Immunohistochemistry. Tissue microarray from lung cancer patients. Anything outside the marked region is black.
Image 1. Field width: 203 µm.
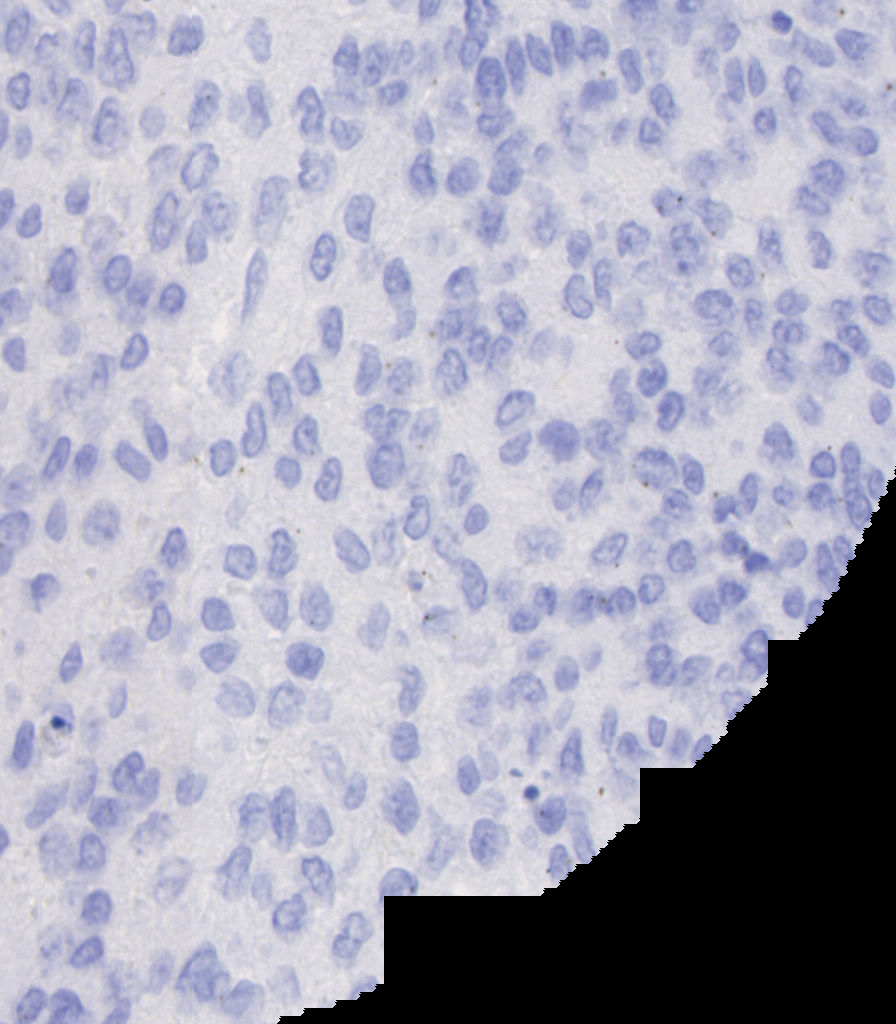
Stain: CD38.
Tissue type: tumor.
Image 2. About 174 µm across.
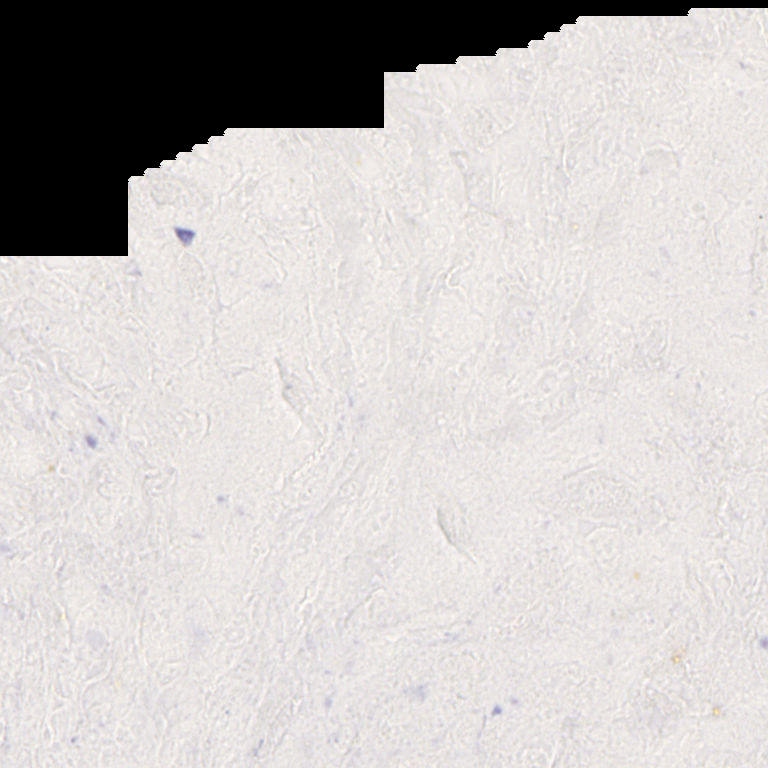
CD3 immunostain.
Predominantly necrotic tissue.